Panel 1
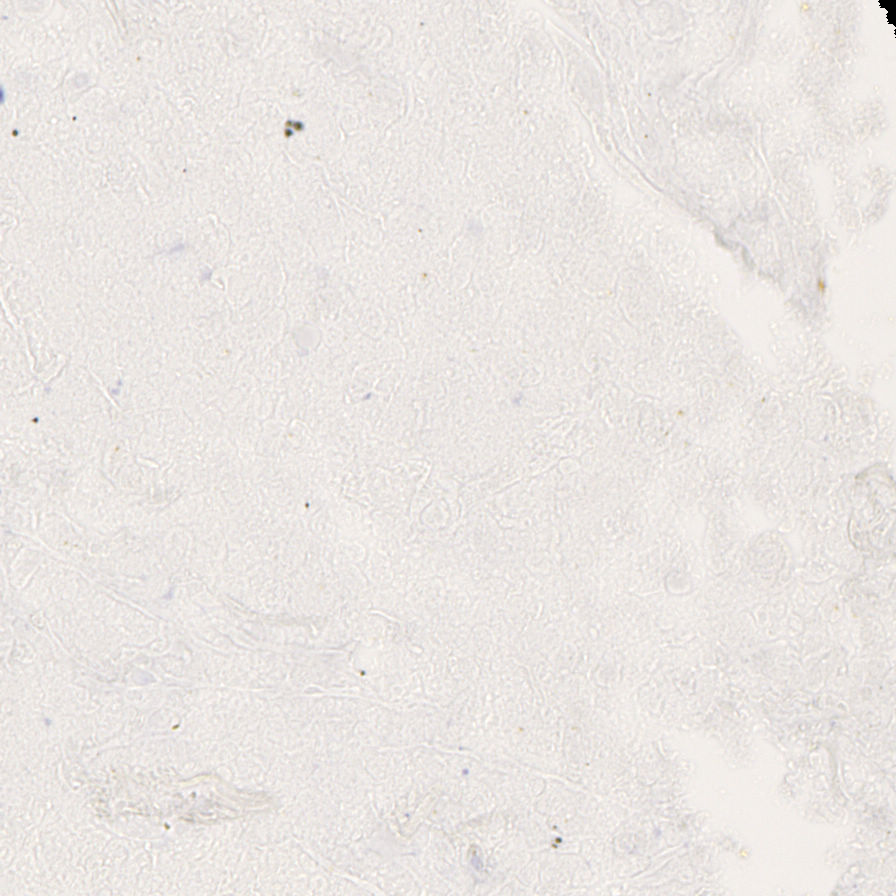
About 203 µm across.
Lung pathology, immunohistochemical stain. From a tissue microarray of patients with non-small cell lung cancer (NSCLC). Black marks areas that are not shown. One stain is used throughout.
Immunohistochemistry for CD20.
Predominantly necrotic tissue.
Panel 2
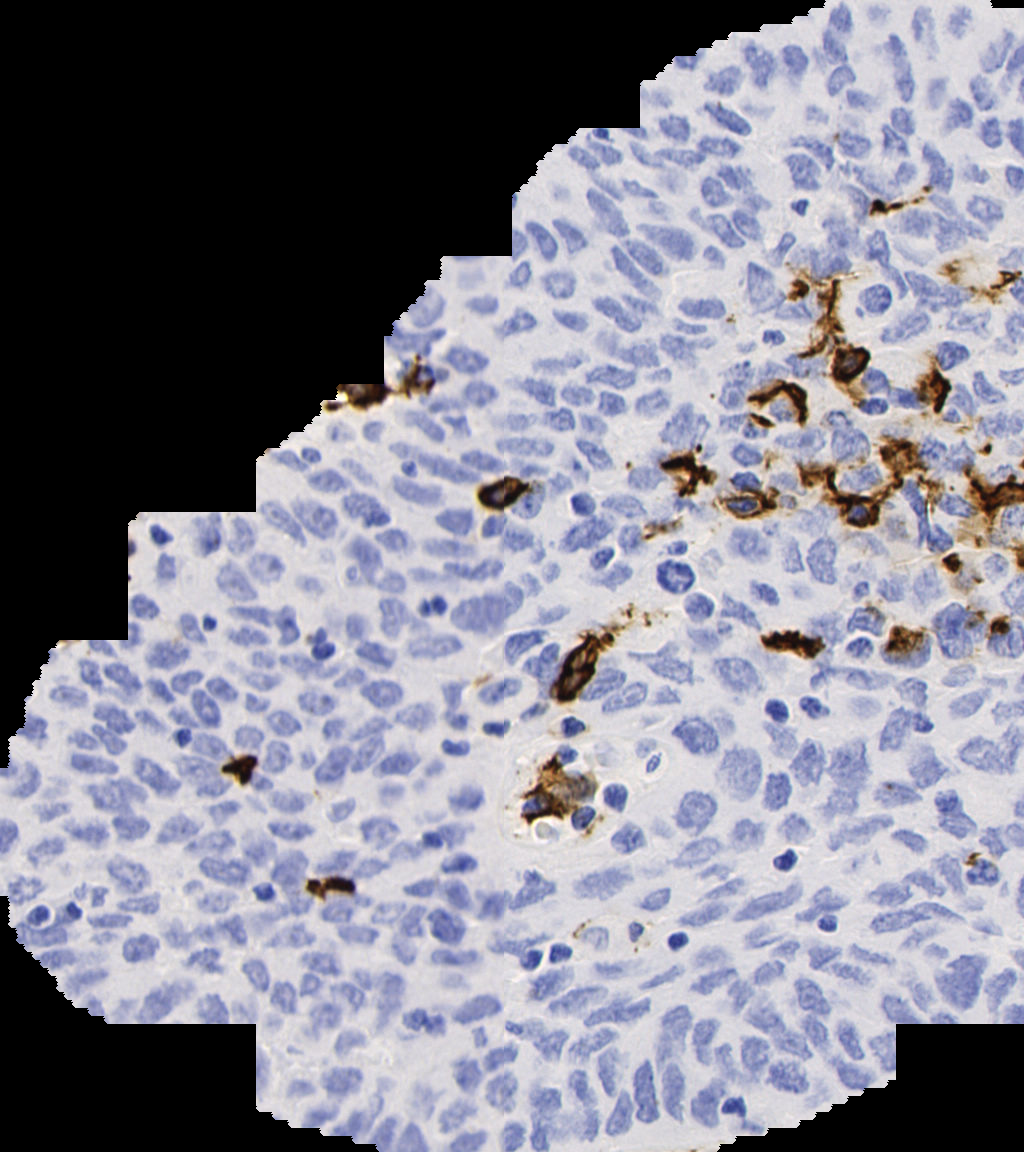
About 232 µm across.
Predominantly tumor tissue.
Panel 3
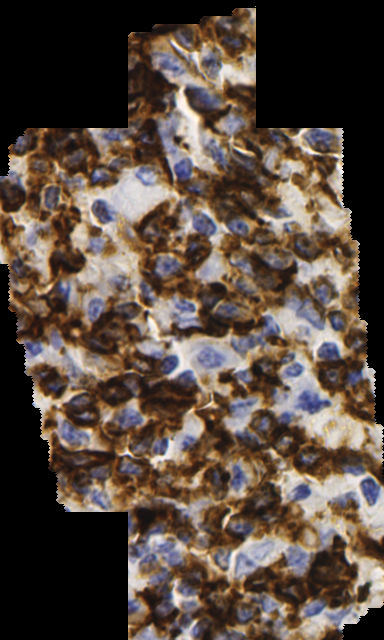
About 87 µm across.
Predominantly immune cells.
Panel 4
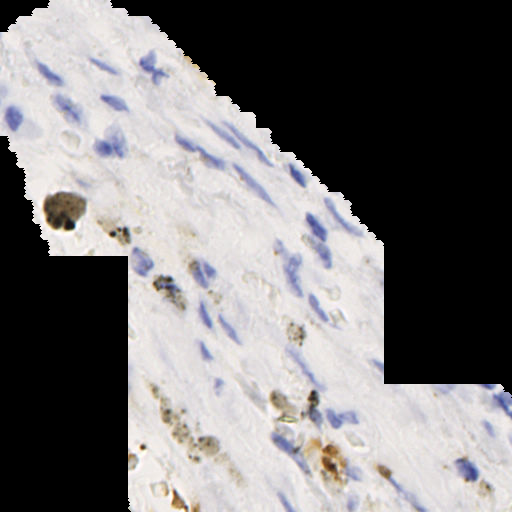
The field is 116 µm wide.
Stromal tissue.